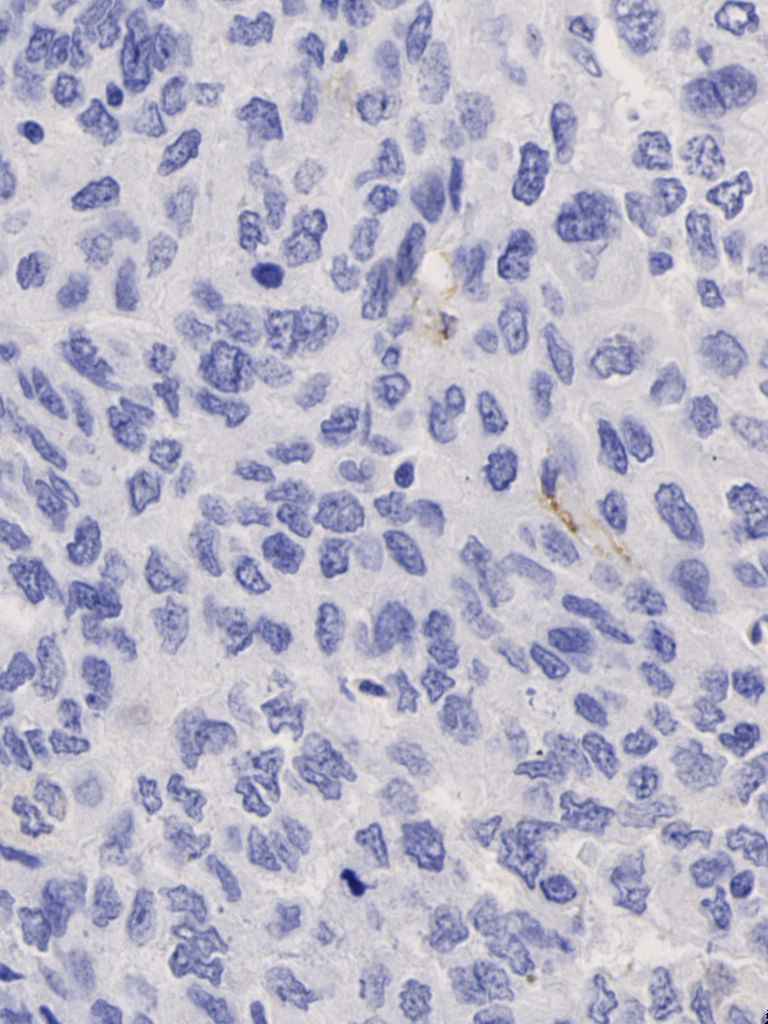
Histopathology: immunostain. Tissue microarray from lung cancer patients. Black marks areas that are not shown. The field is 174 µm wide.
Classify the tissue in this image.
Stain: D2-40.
Tumor cells.